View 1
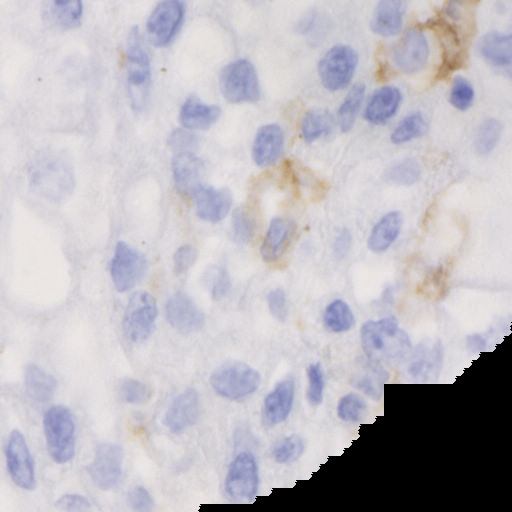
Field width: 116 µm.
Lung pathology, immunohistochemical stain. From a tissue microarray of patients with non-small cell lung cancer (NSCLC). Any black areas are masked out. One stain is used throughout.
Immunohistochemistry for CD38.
The field consists mainly of tumor tissue.
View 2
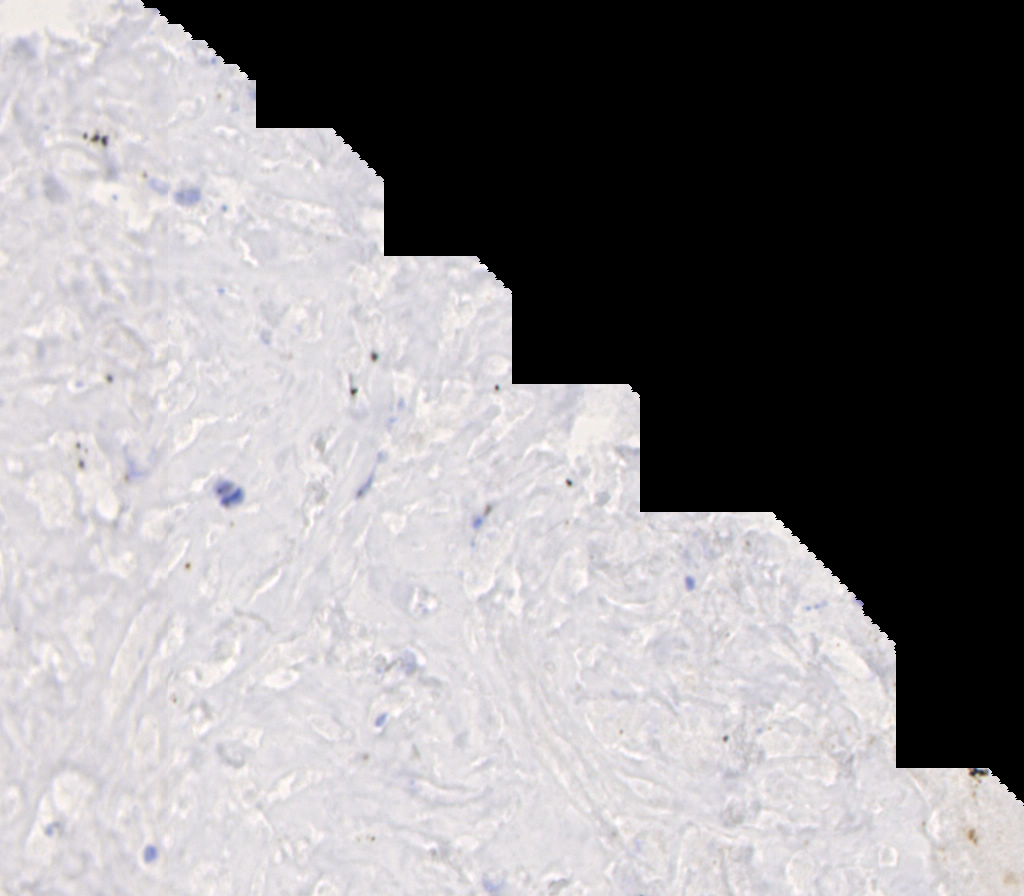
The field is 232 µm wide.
Tissue type: necrosis.
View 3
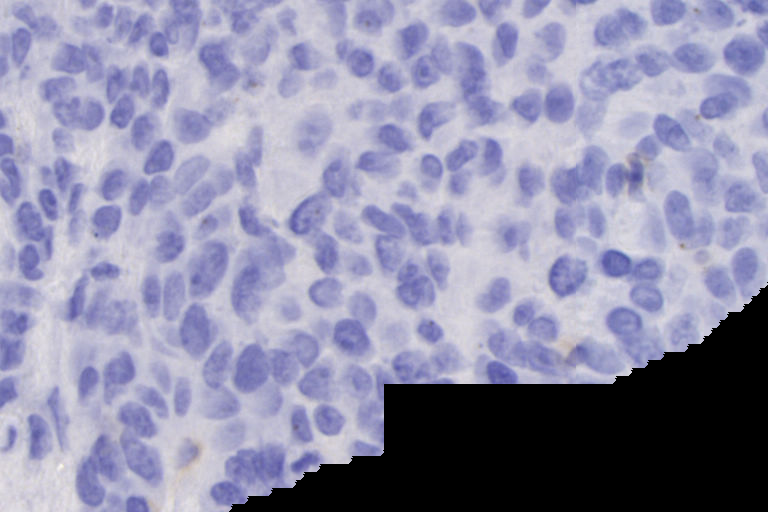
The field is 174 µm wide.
Tumor tissue.